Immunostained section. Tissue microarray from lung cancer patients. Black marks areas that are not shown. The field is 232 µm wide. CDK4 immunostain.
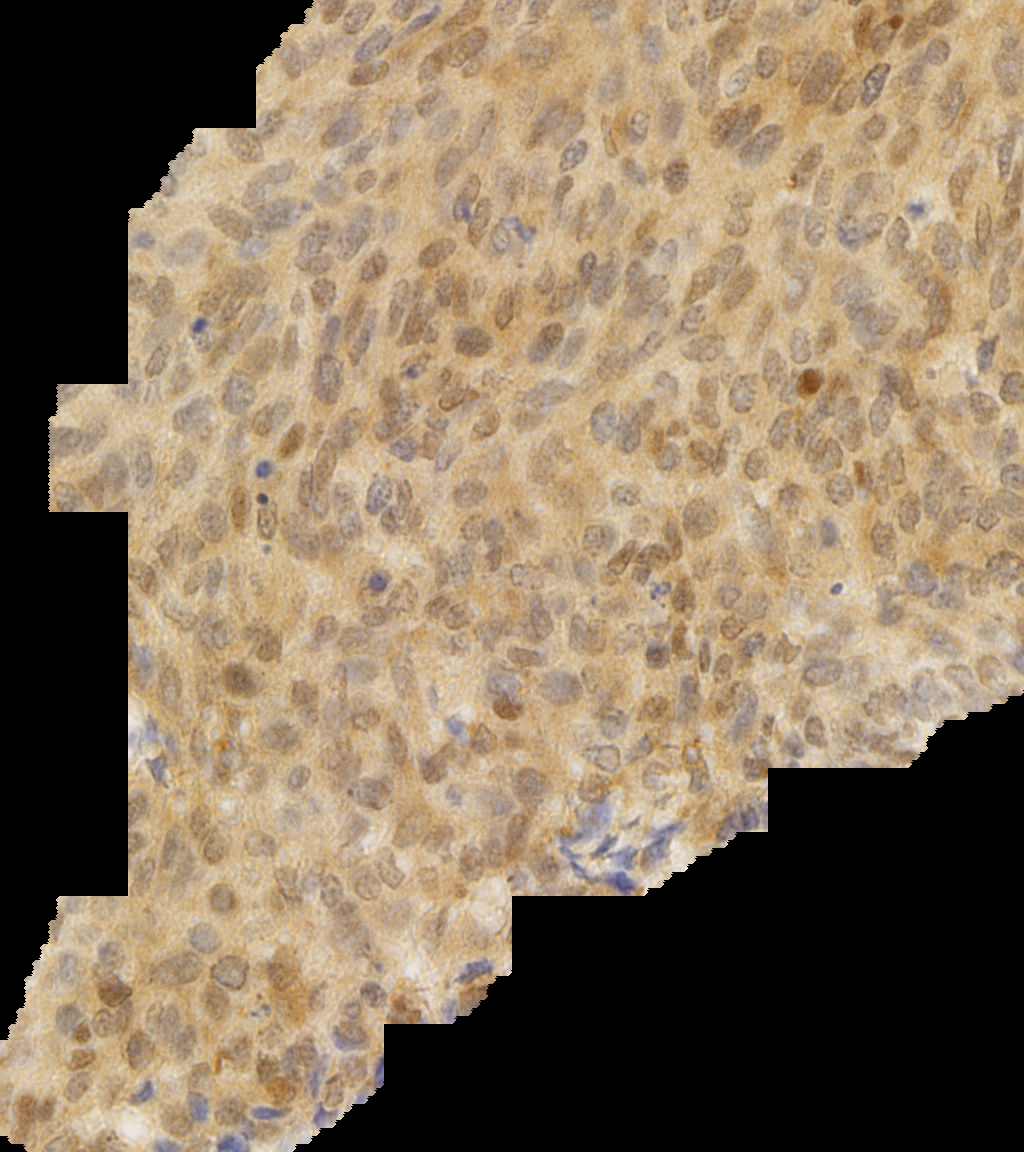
Tissue: tumor